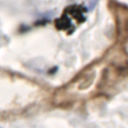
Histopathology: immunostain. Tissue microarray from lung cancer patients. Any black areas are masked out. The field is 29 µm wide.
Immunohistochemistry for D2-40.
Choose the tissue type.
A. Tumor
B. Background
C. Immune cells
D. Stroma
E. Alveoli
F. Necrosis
E. Alveoli